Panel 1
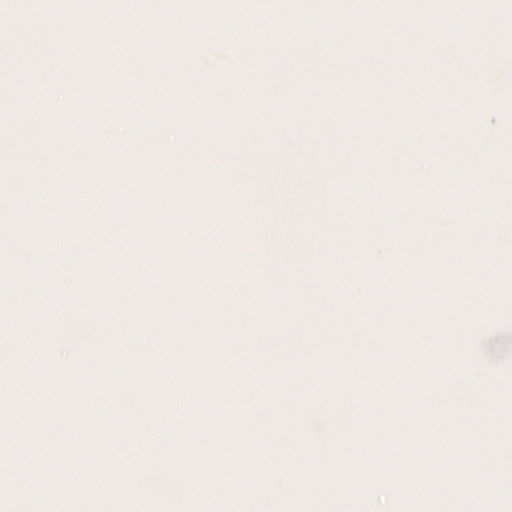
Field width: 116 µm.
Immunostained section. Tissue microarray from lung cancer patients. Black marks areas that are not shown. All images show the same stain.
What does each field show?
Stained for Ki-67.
Background.
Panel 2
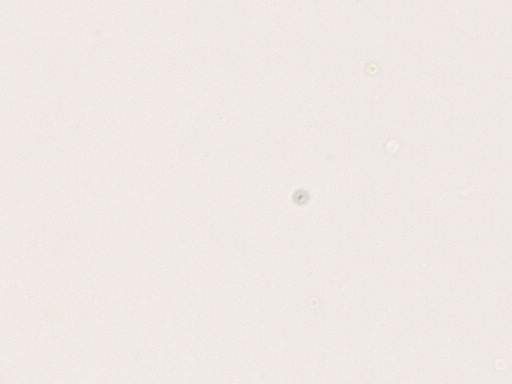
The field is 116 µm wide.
Background.
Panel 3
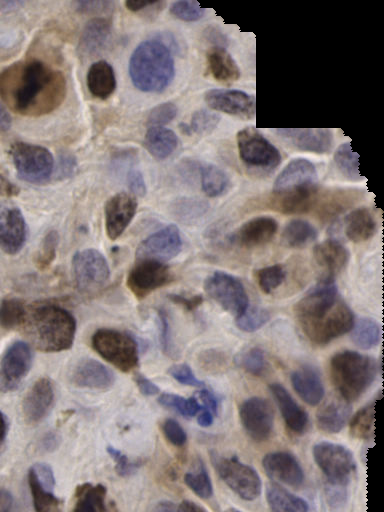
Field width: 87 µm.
Tumor.
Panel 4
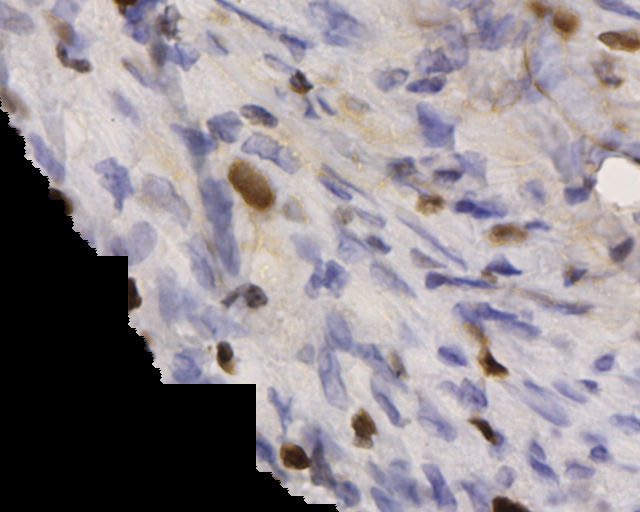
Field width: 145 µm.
Stromal tissue.